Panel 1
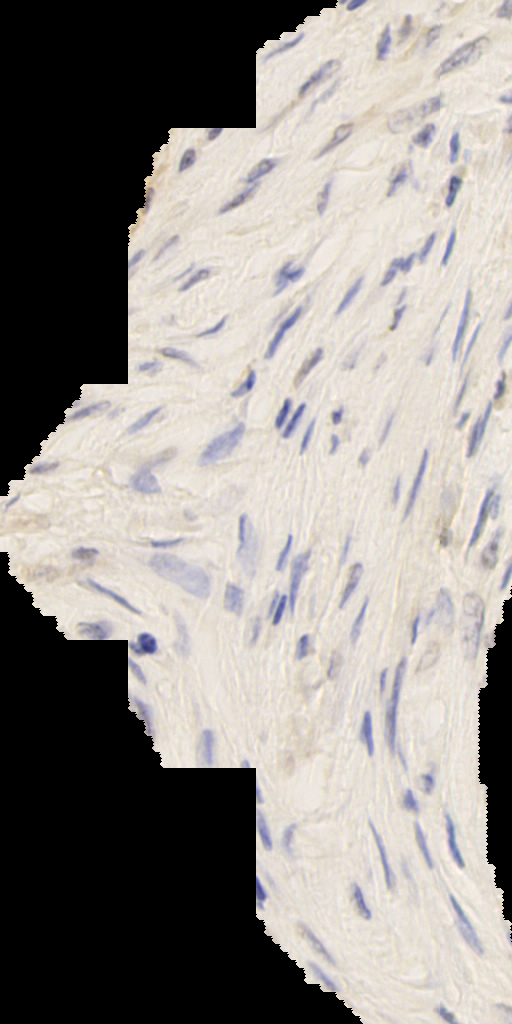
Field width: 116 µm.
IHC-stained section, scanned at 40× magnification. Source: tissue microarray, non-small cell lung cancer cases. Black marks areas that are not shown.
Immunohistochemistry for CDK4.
This field shows stromal tissue.
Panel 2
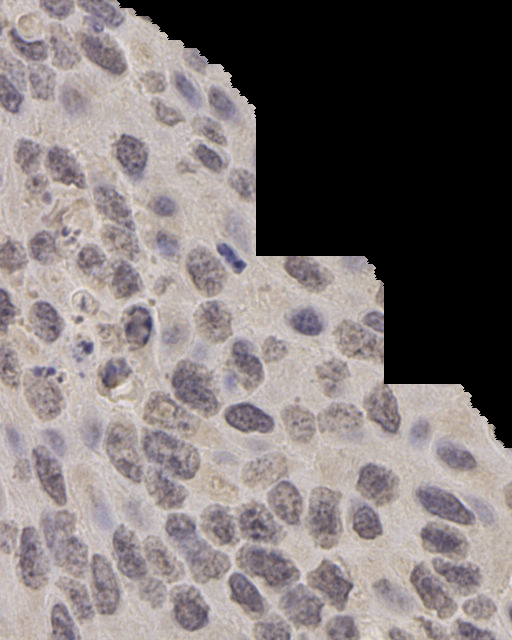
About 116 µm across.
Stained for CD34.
Predominantly tumor.
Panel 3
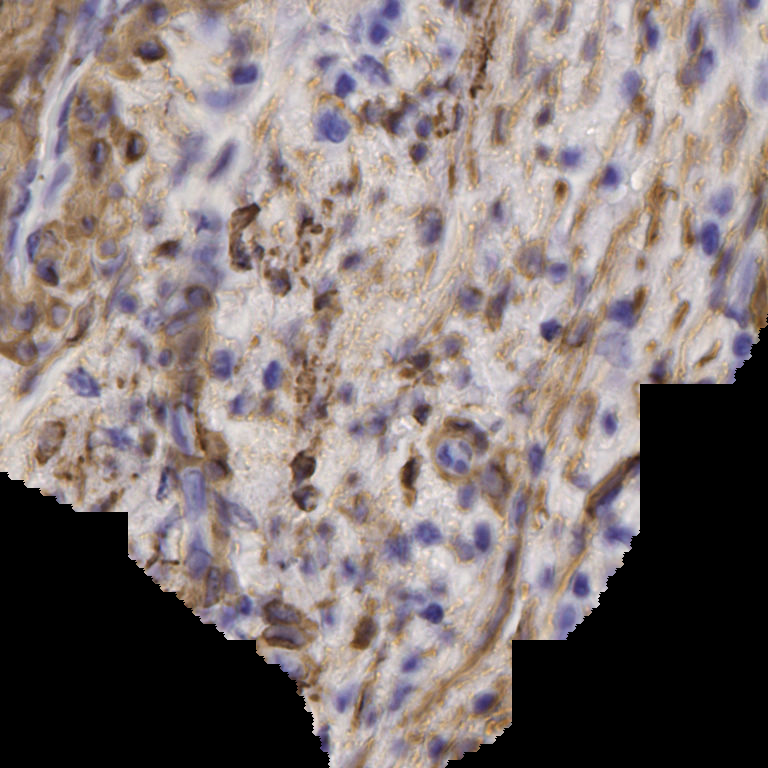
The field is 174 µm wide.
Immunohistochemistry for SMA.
Tissue type: stromal tissue.